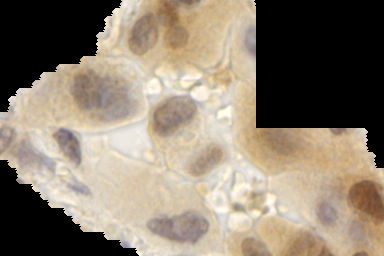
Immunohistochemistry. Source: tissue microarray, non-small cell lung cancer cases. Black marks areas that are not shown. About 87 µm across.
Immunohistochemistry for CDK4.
The field consists mainly of tumor.